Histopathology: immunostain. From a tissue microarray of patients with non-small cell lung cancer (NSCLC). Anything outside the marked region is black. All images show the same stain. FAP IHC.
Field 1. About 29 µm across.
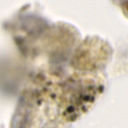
Tissue type: alveoli.
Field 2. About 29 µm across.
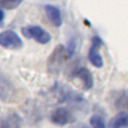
The region was marked as alveoli.